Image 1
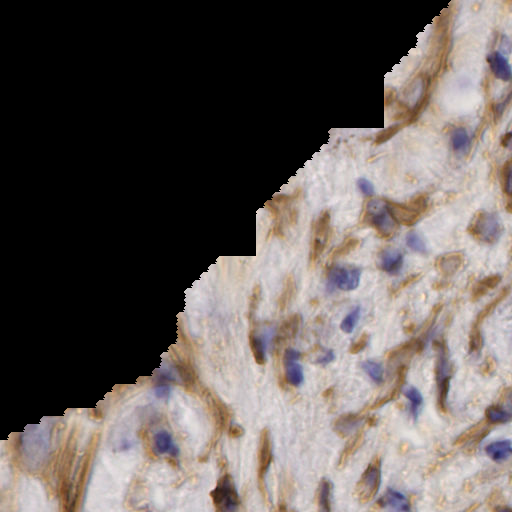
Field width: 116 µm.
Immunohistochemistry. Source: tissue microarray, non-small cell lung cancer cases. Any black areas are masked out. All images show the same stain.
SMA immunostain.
Predominantly stroma.
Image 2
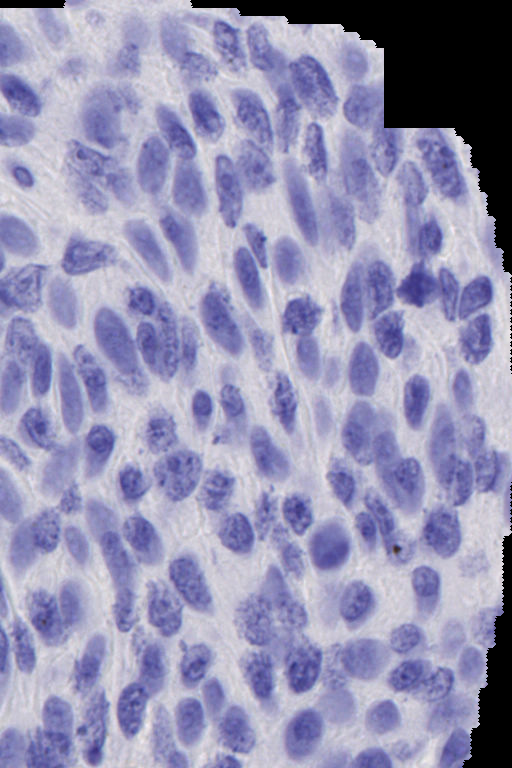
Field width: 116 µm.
Tissue type: tumor.